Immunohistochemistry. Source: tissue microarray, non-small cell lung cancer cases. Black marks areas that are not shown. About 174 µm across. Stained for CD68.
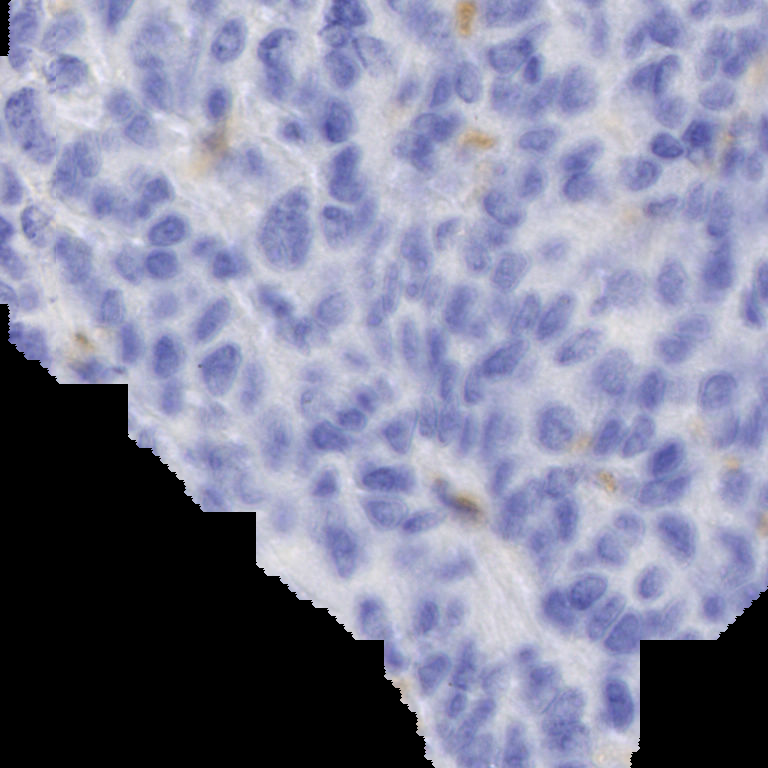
Tissue type: tumor cells.